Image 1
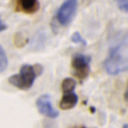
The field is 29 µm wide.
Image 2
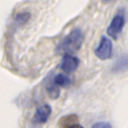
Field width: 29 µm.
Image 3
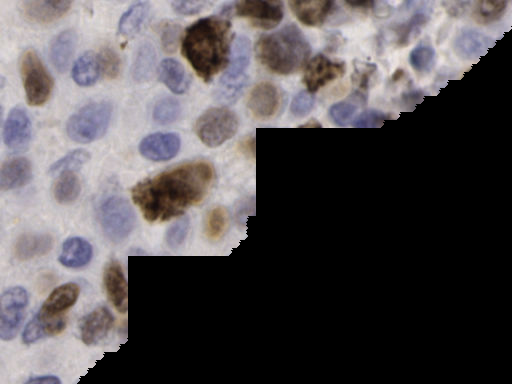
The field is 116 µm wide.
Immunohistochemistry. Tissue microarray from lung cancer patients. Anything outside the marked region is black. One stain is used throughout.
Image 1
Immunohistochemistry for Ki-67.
This field shows alveoli.
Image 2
Predominantly alveoli.
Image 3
This field shows tumor cells.